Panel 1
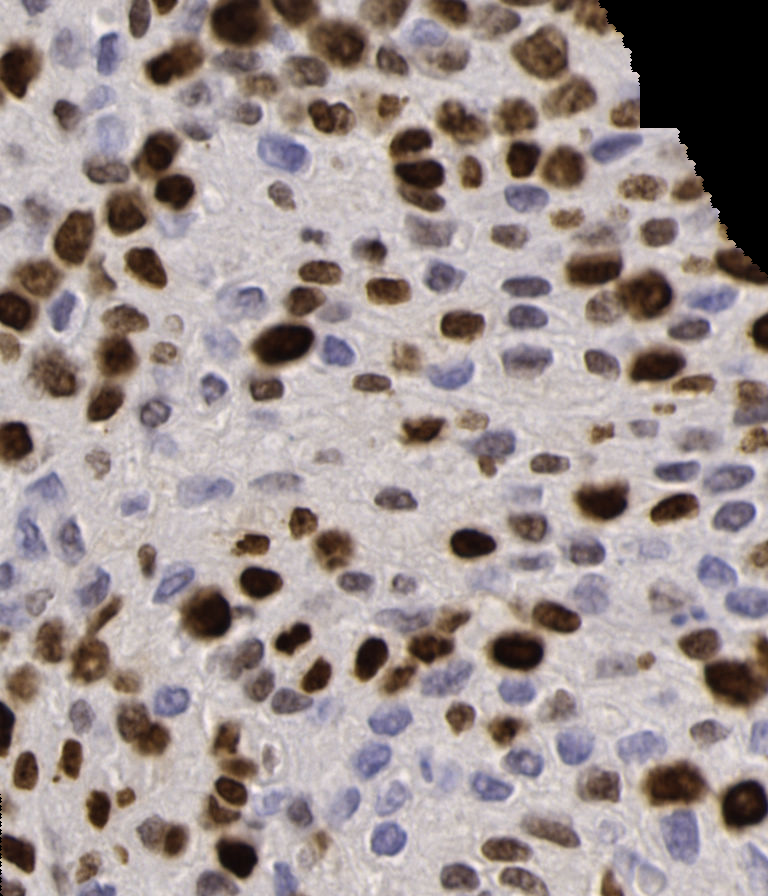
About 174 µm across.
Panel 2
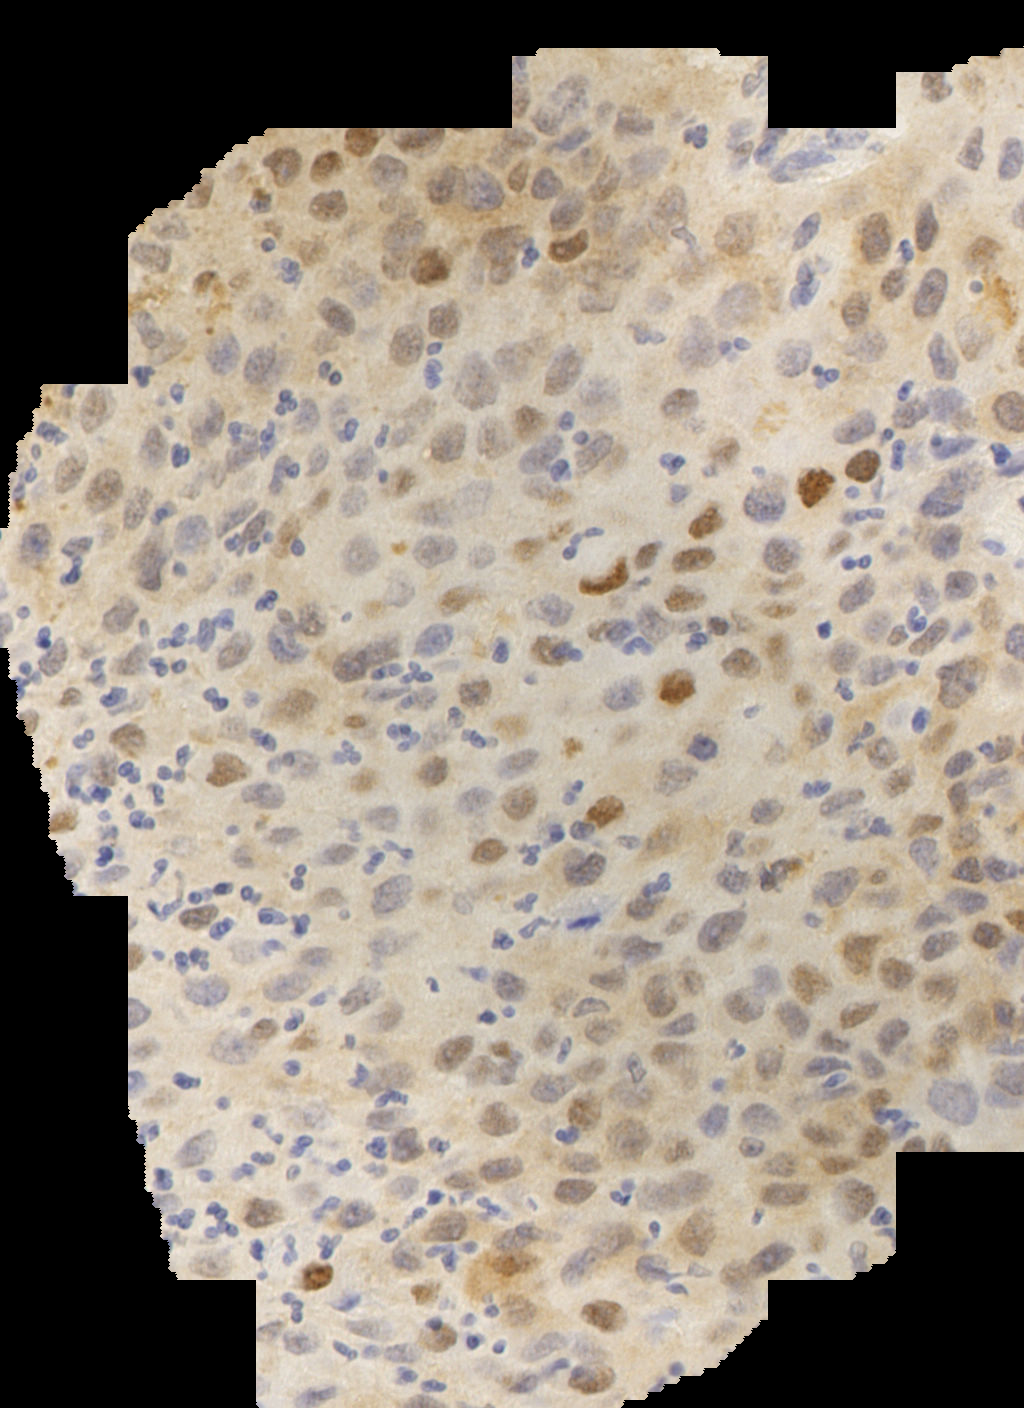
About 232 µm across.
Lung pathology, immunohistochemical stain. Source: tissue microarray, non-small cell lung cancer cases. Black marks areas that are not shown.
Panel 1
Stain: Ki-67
Tissue: tumor
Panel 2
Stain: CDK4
Tissue: tumor